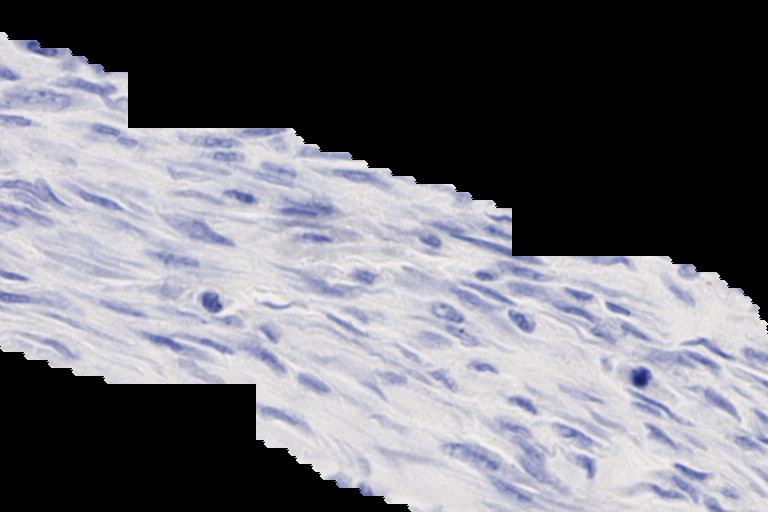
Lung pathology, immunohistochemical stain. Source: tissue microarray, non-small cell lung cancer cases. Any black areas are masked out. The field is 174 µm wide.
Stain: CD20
Tissue: stroma